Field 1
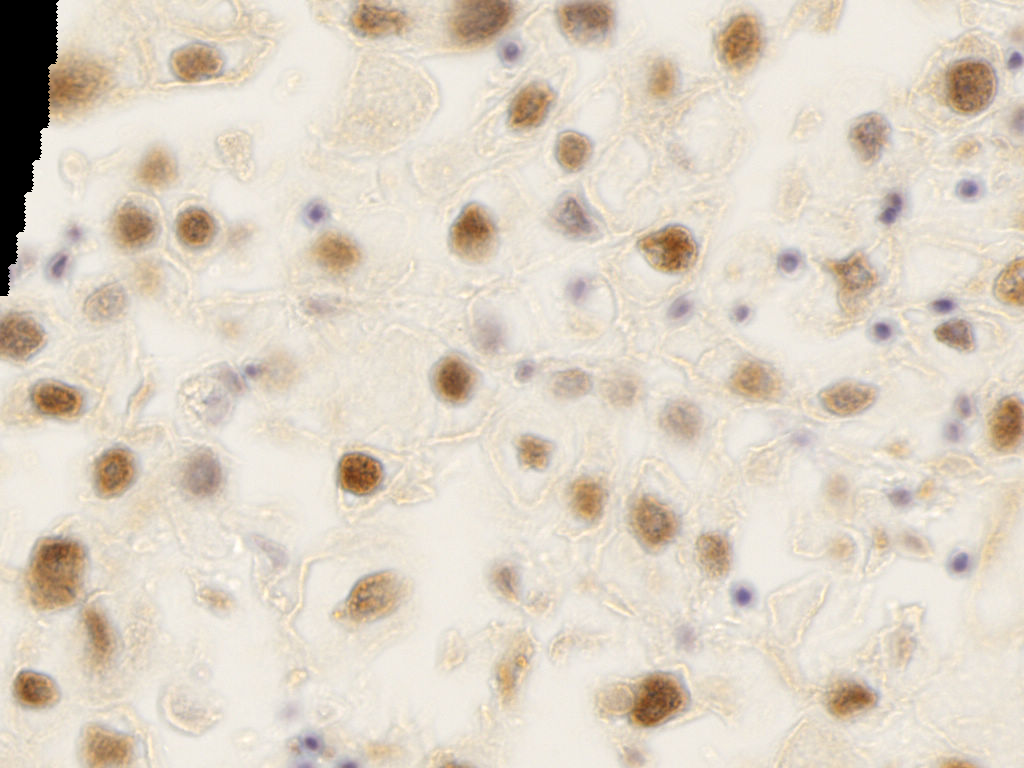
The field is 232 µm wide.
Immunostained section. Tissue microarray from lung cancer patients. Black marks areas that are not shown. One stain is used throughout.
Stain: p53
Tissue: tumor
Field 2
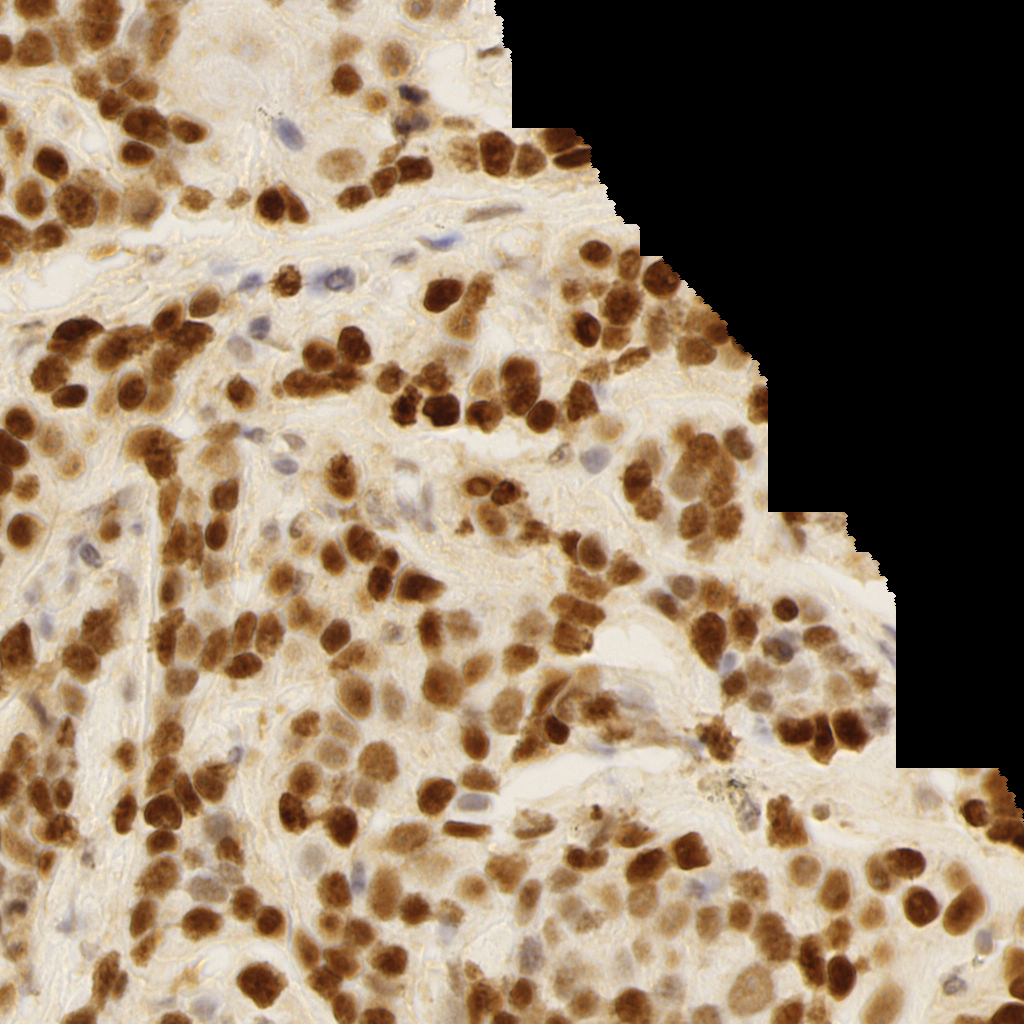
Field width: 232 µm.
Tissue: tumor
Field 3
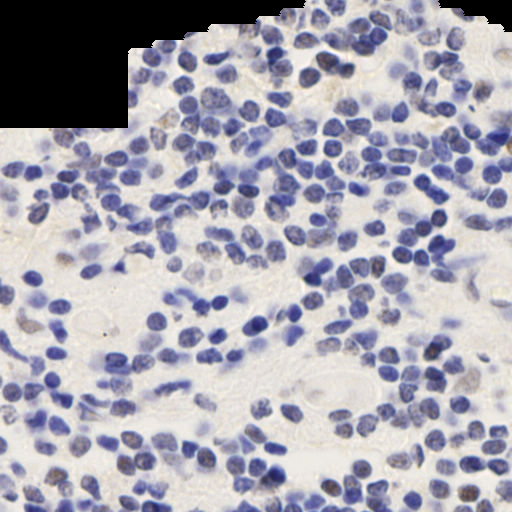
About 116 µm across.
Tissue: immune cells
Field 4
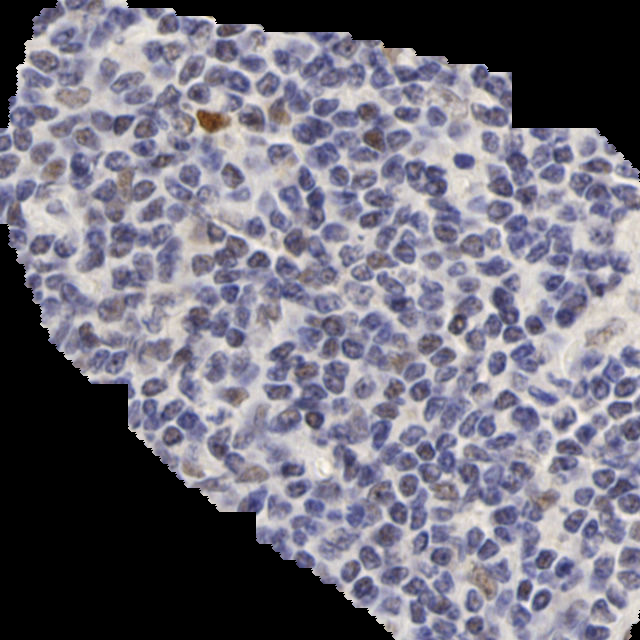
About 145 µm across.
Tissue: immune cells